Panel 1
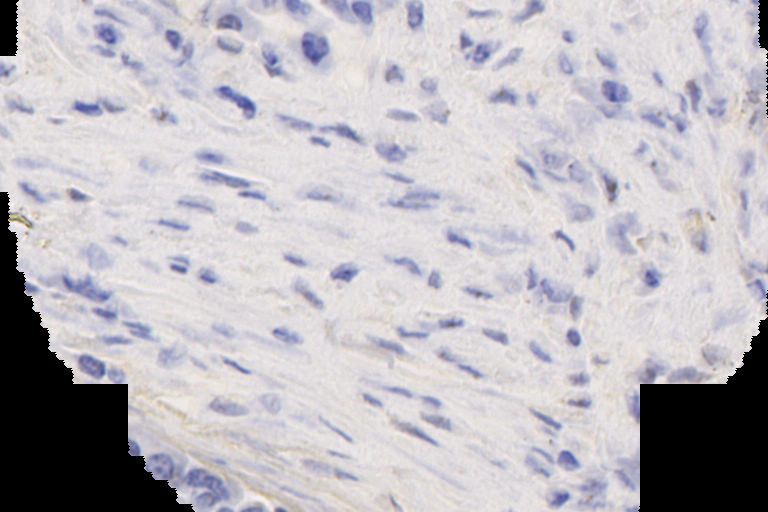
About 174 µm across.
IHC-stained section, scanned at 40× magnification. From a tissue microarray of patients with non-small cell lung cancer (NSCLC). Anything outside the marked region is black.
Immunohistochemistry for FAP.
{"tissue": "stroma"}
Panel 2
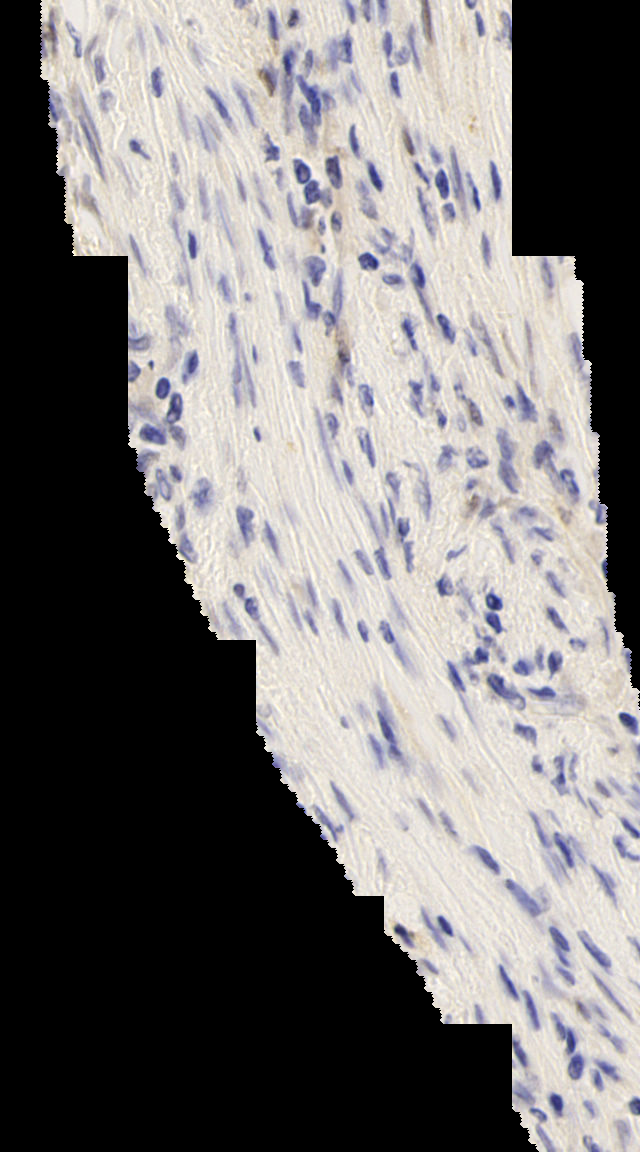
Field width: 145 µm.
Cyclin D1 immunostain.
{"tissue": "stroma"}